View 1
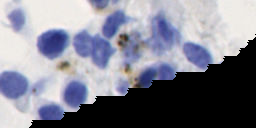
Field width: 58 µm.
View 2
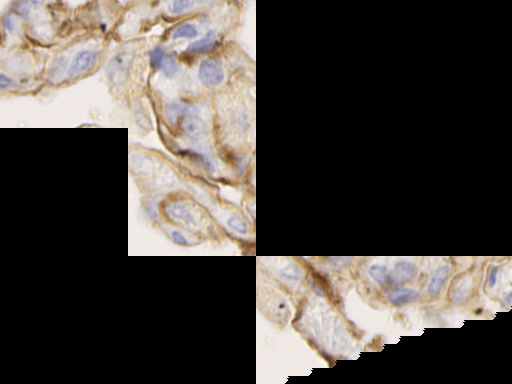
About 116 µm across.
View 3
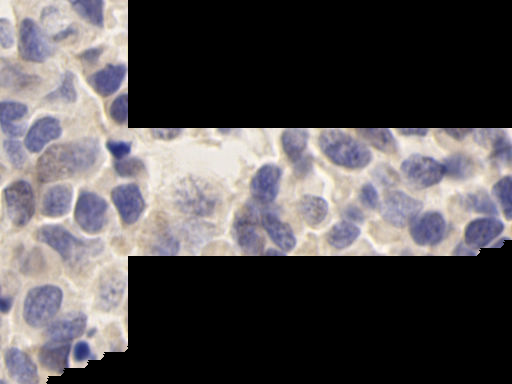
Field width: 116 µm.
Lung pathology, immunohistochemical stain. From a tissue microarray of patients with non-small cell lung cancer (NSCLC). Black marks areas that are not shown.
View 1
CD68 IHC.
Tissue type: alveolar tissue.
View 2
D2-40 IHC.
The field consists mainly of alveolar tissue.
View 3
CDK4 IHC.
Tissue type: tumor tissue.